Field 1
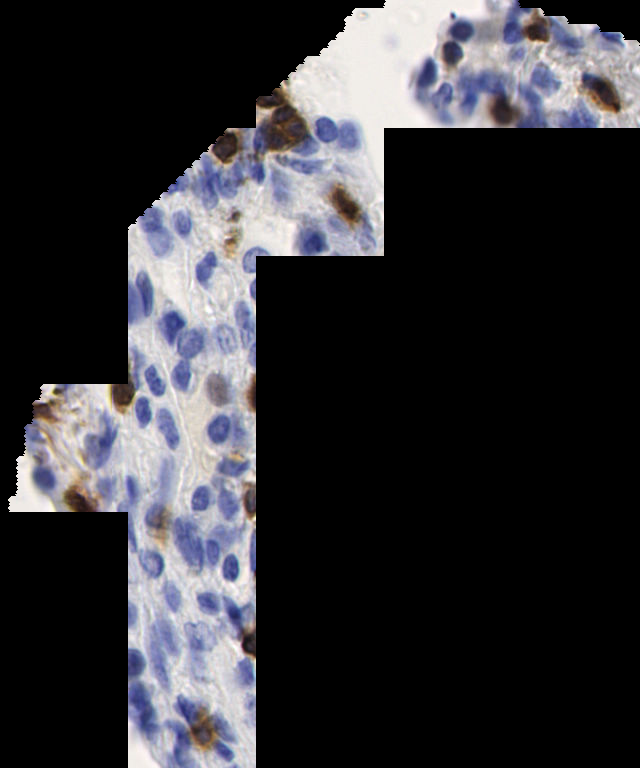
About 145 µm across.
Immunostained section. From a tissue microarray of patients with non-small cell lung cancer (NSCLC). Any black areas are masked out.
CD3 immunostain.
Predominantly alveolar tissue.
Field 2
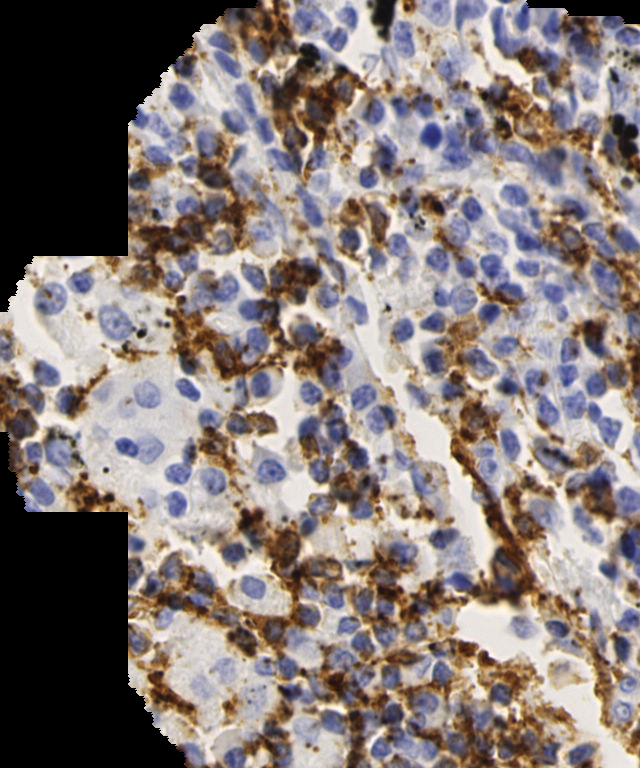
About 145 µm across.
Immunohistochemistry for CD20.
The field consists mainly of immune cells.
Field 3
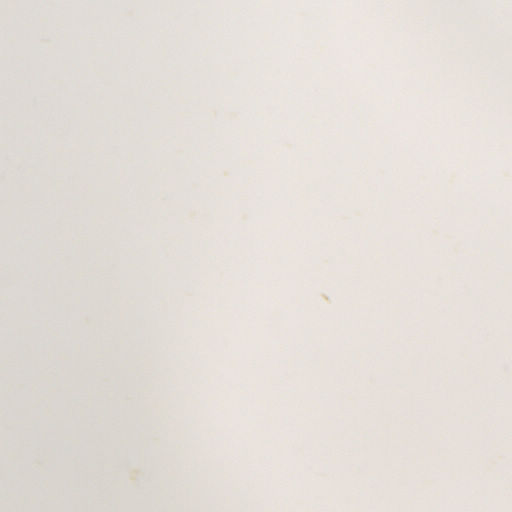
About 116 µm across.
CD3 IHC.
Labeled "background".
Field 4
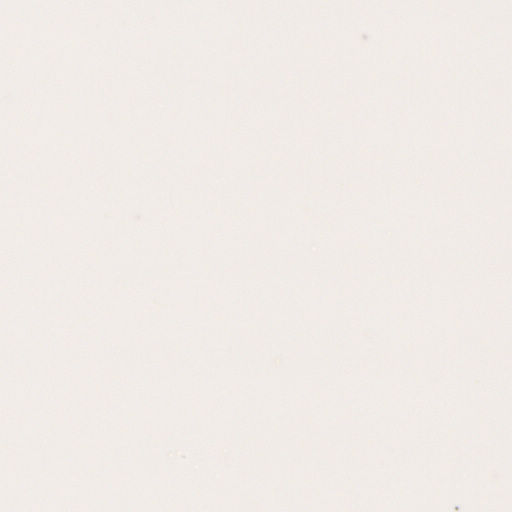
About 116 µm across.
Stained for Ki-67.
Labeled "background".
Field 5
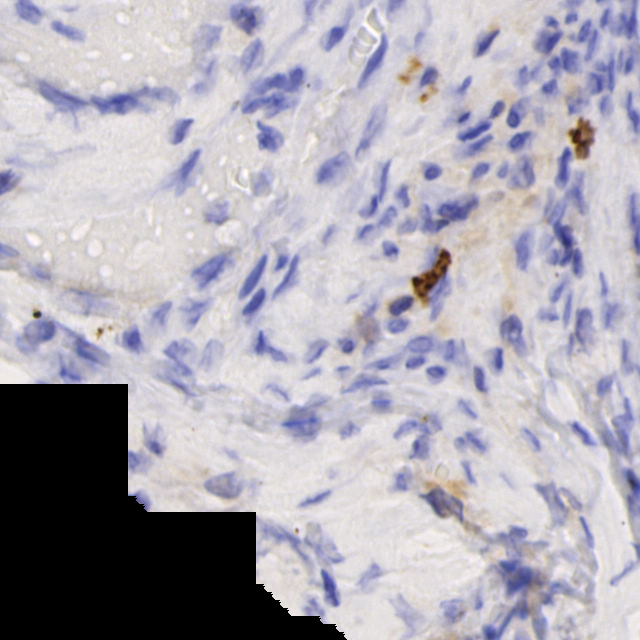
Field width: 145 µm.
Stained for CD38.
The region was marked as stromal tissue.
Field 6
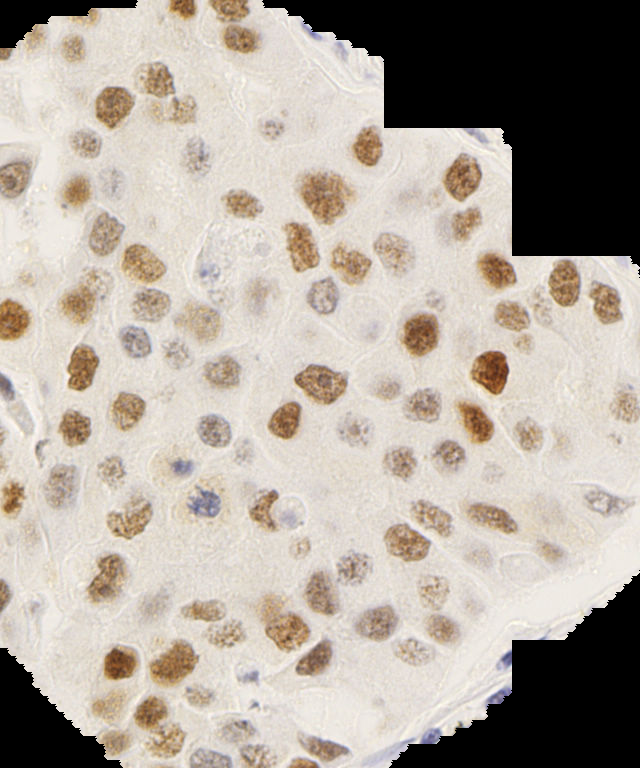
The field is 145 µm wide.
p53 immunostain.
The field consists mainly of tumor cells.